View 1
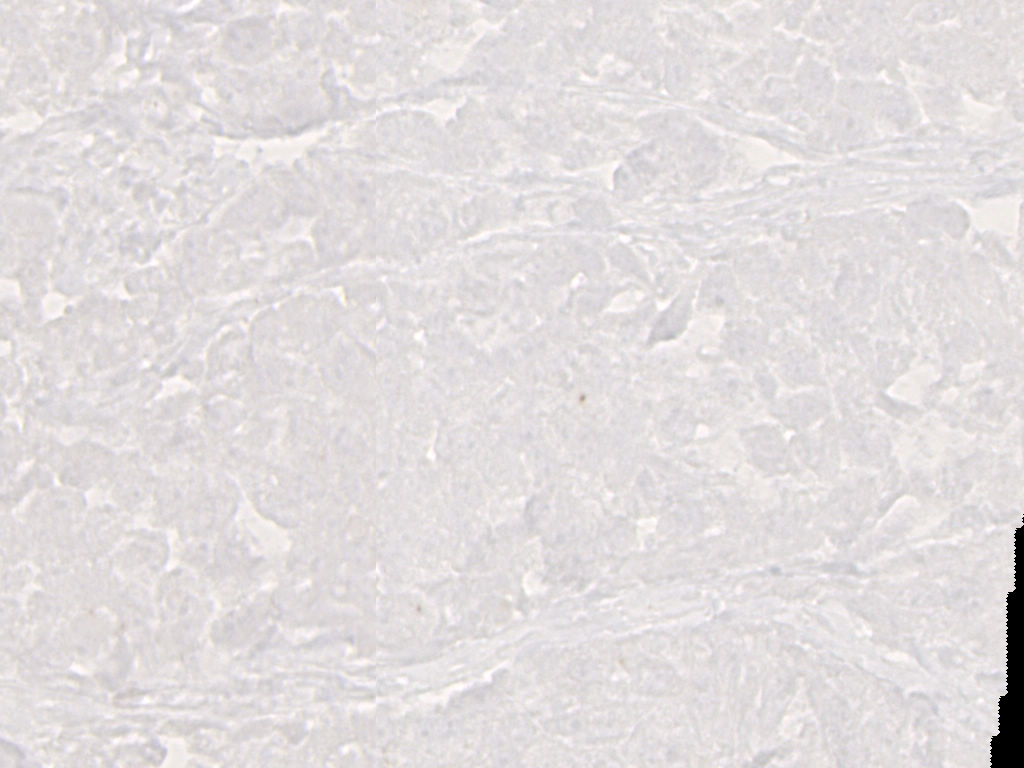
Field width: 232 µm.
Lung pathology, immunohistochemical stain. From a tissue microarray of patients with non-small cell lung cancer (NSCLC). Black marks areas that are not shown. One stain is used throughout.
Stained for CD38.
{"tissue": "necrosis"}
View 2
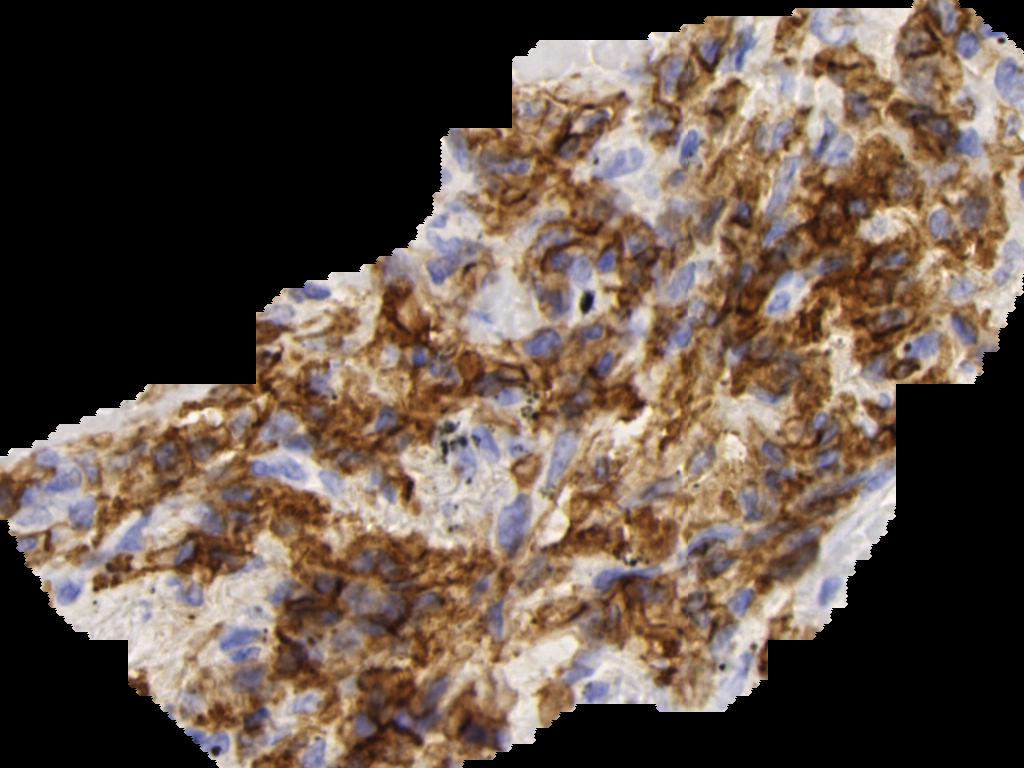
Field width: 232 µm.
{"tissue": "immune cells"}